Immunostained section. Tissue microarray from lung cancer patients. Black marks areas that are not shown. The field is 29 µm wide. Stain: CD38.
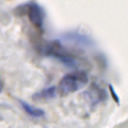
The field consists mainly of alveoli.